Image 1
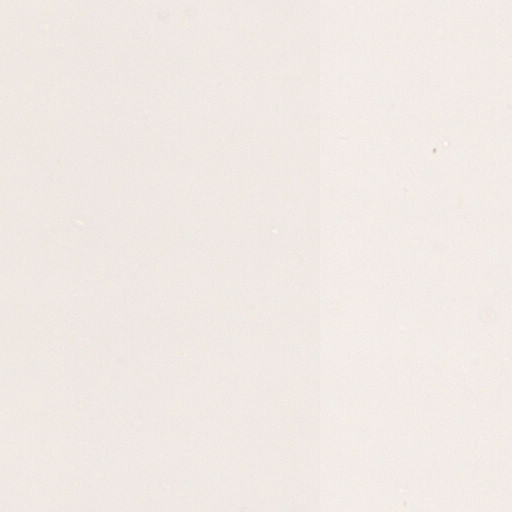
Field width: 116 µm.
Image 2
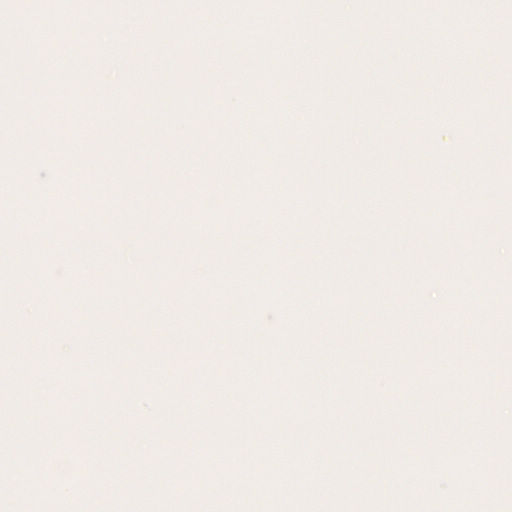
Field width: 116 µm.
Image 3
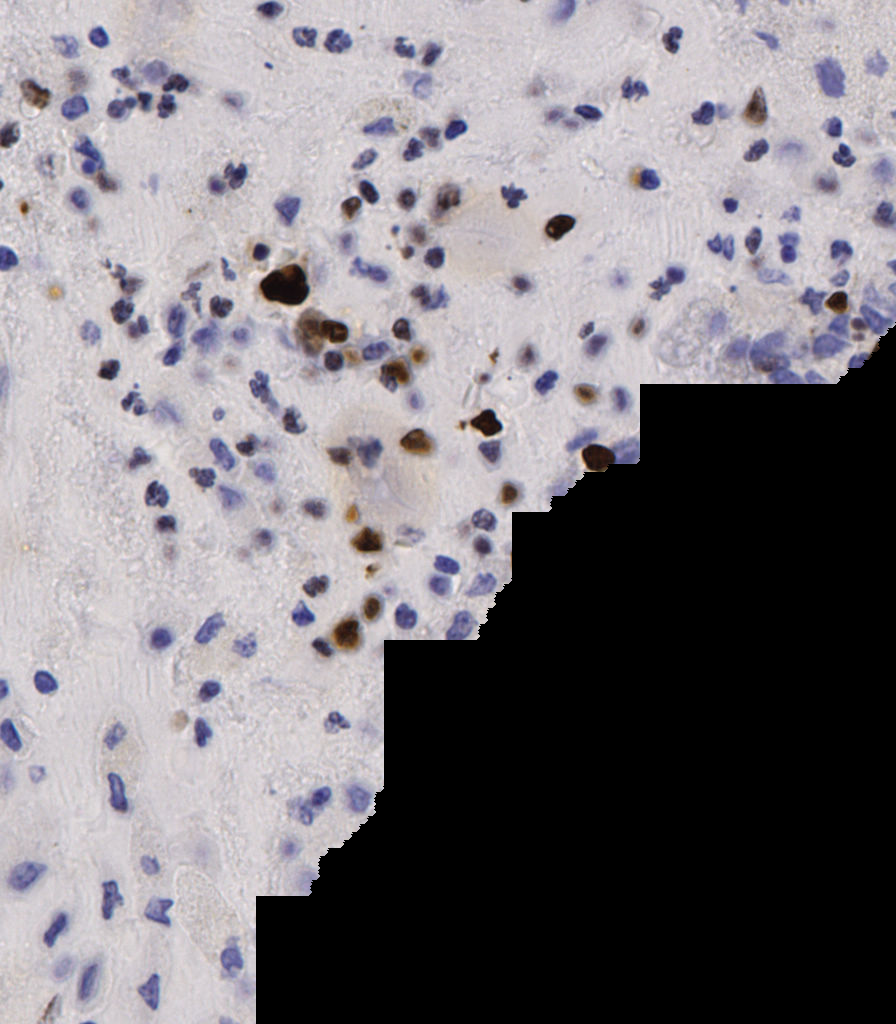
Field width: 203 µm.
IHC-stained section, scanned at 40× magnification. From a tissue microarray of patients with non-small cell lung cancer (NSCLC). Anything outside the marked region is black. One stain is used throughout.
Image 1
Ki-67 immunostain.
Tissue type: background.
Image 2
Background.
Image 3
The region was marked as stromal tissue.